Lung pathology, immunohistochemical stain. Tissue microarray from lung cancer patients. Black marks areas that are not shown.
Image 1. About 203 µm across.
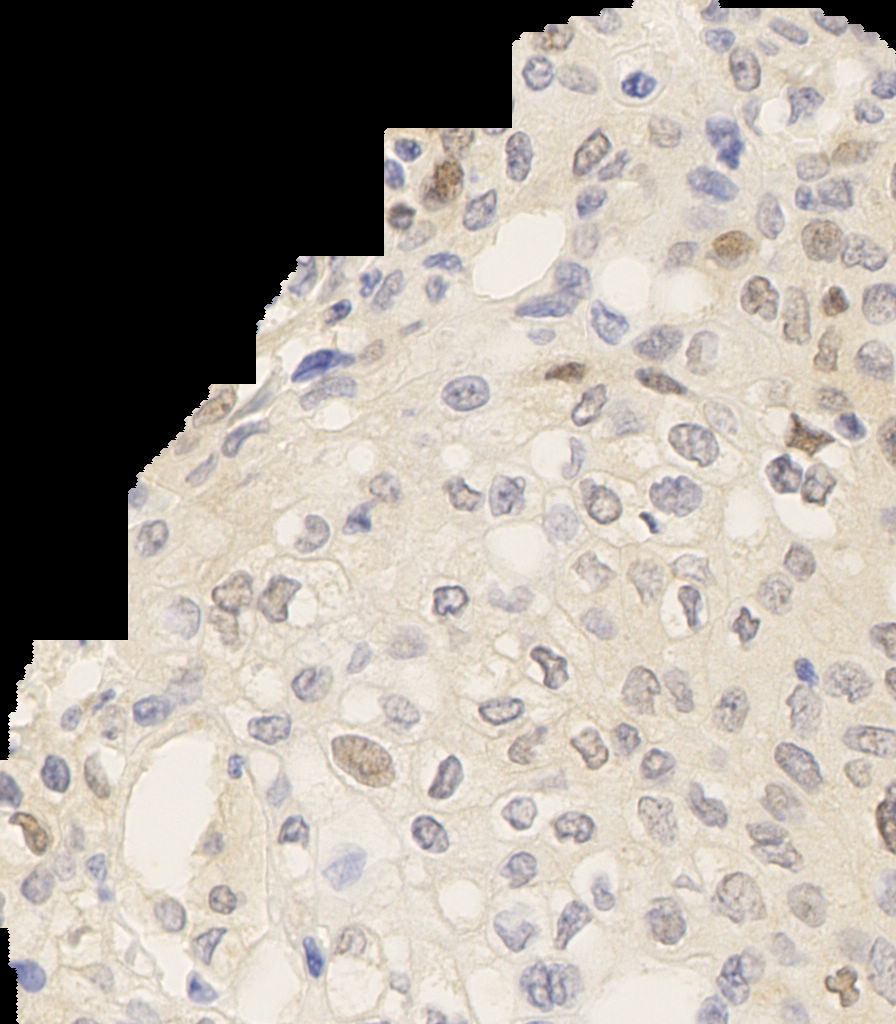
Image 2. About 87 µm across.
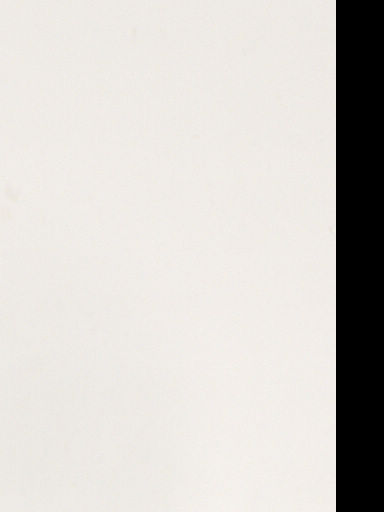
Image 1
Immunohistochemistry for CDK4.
{"tissue": "tumor"}
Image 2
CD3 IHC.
{"tissue": "background"}